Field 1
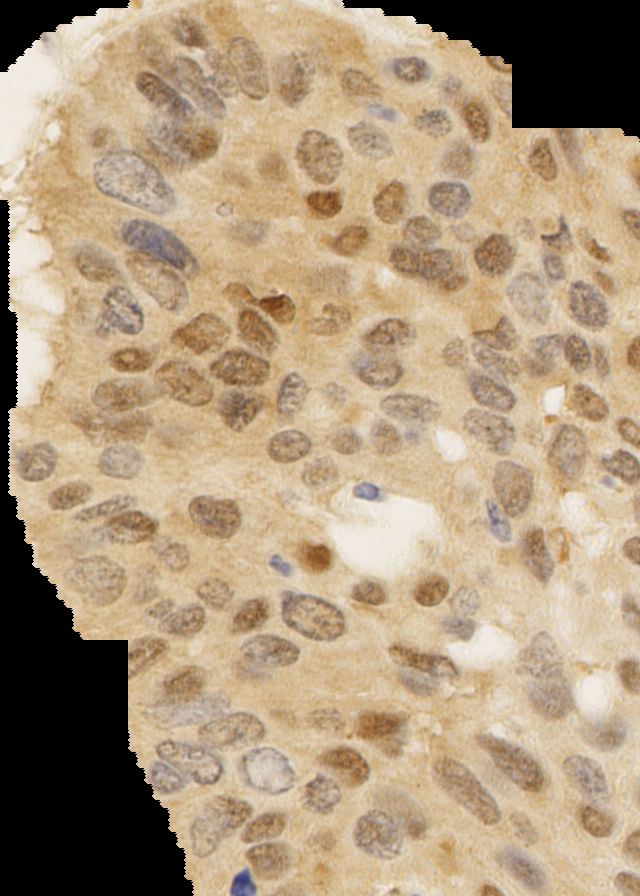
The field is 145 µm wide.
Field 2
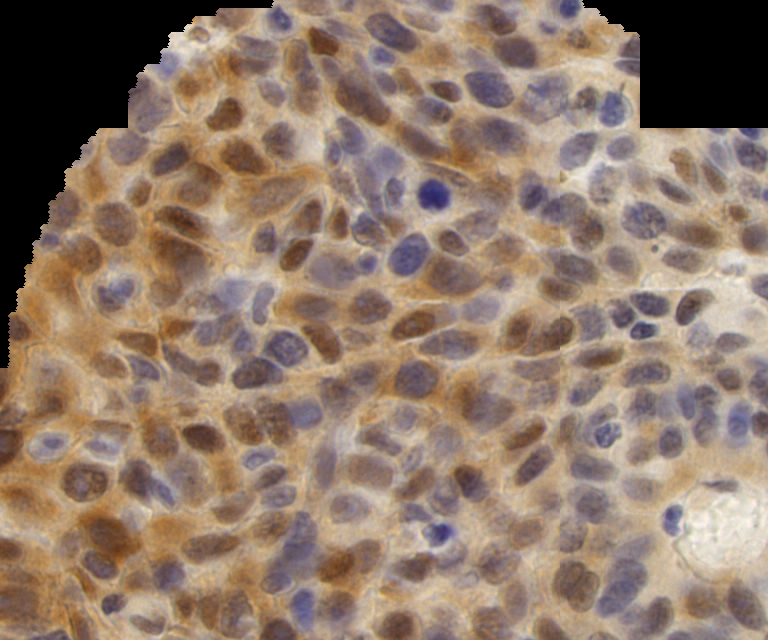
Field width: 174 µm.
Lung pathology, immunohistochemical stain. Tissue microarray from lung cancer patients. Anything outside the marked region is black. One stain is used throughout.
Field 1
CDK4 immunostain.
The field consists mainly of tumor.
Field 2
The region was marked as tumor.